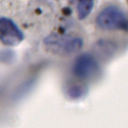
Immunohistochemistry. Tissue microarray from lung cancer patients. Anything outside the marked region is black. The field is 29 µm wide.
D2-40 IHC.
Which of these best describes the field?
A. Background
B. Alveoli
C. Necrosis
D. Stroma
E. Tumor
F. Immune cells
B. Alveoli